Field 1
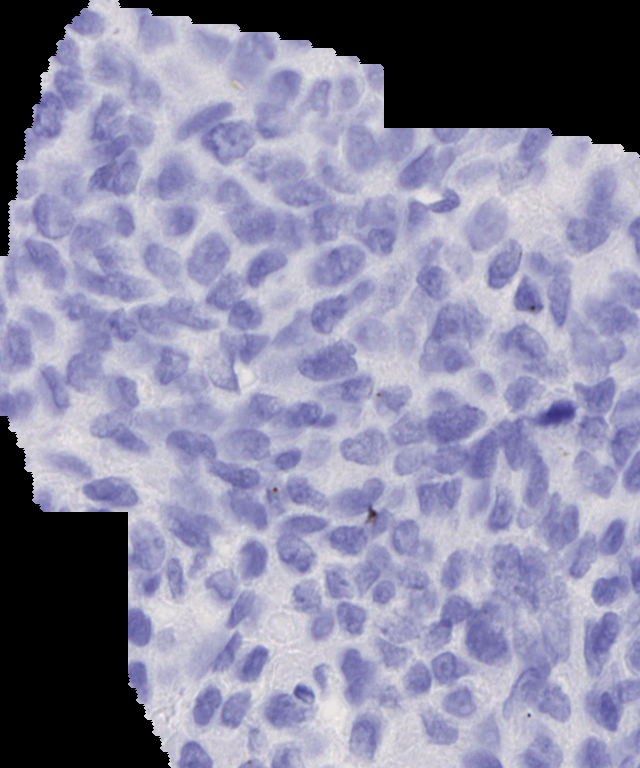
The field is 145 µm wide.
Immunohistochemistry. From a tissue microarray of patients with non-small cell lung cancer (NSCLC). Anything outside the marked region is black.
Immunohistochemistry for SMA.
Tissue type: tumor tissue.
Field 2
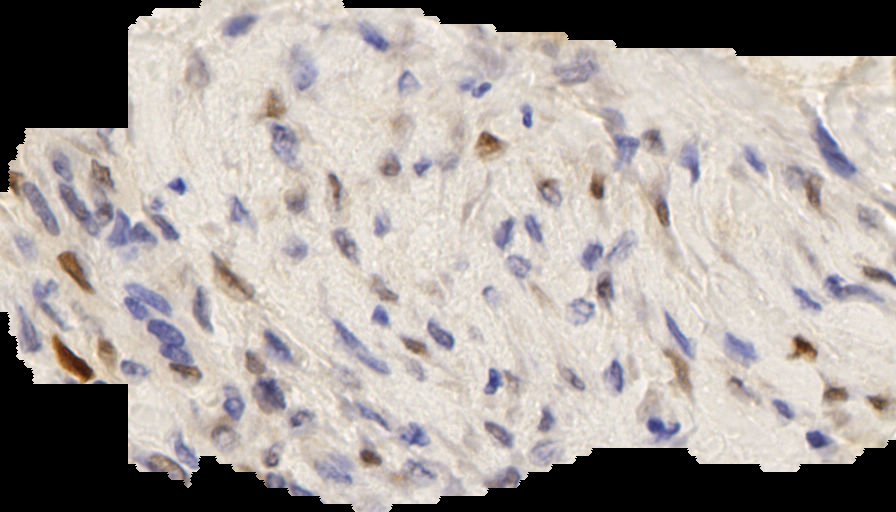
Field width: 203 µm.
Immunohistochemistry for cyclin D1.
The field consists mainly of stromal tissue.
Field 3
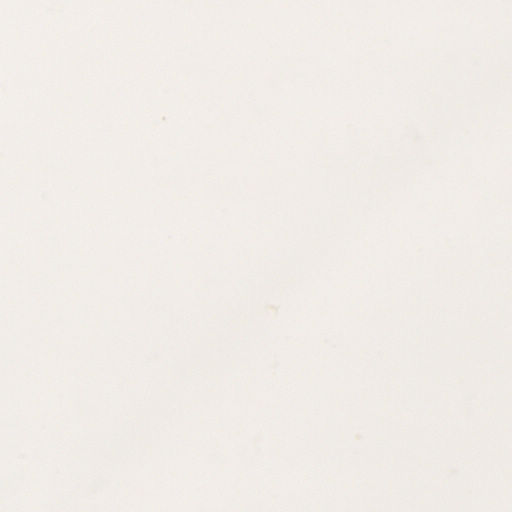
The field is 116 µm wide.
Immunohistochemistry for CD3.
Background.